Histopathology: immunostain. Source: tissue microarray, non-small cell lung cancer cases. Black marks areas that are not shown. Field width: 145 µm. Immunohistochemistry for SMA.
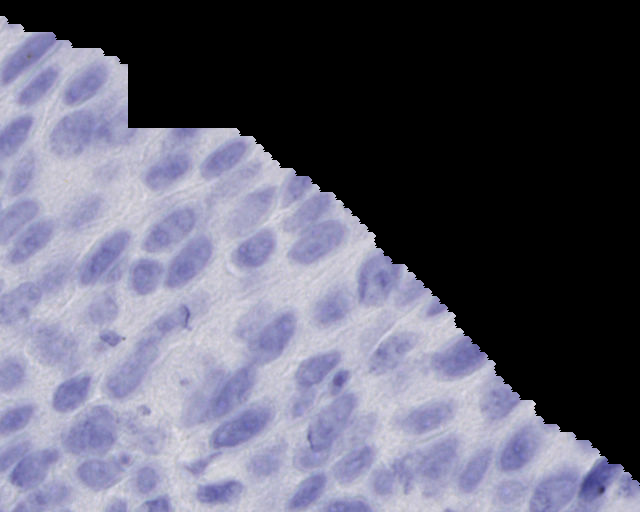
Tissue type: tumor.